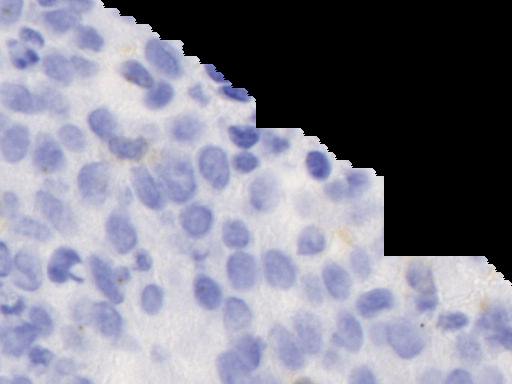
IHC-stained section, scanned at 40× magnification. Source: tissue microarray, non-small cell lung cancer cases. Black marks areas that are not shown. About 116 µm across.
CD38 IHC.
Tissue type: tumor tissue.